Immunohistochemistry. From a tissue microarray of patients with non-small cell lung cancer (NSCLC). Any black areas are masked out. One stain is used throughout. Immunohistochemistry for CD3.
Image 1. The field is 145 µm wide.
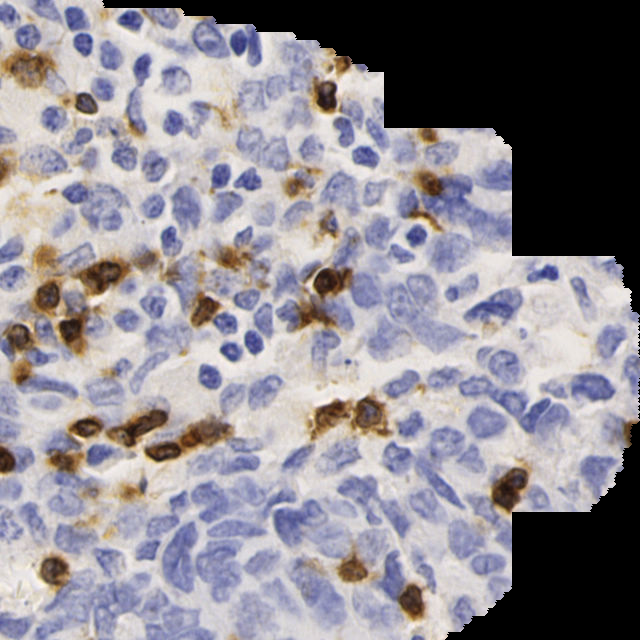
Tissue type: tumor cells.
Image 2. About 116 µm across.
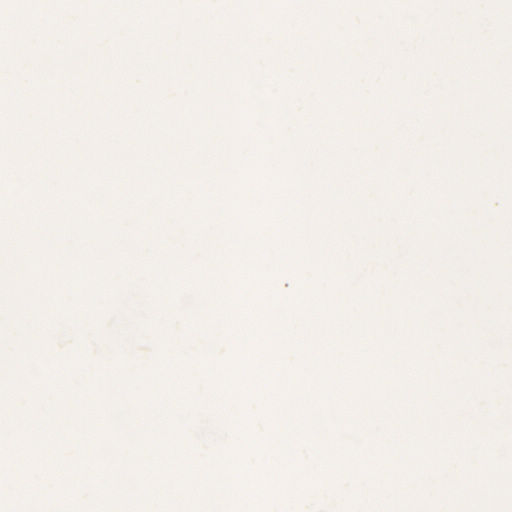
Background.
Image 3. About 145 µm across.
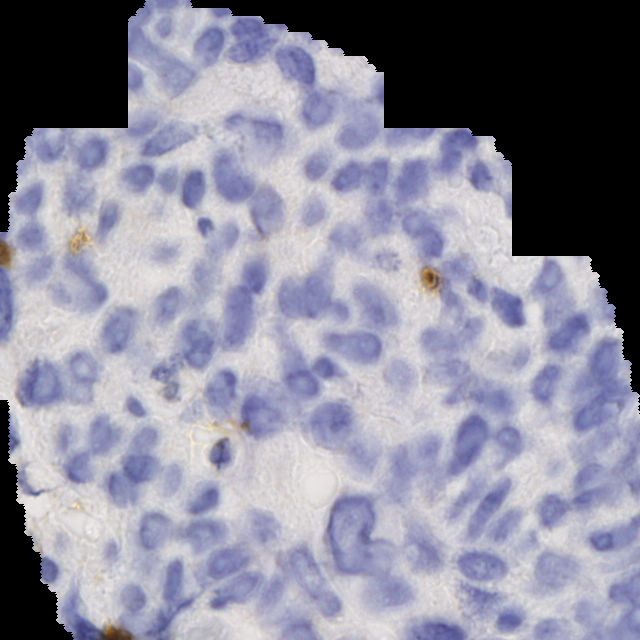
Predominantly tumor cells.